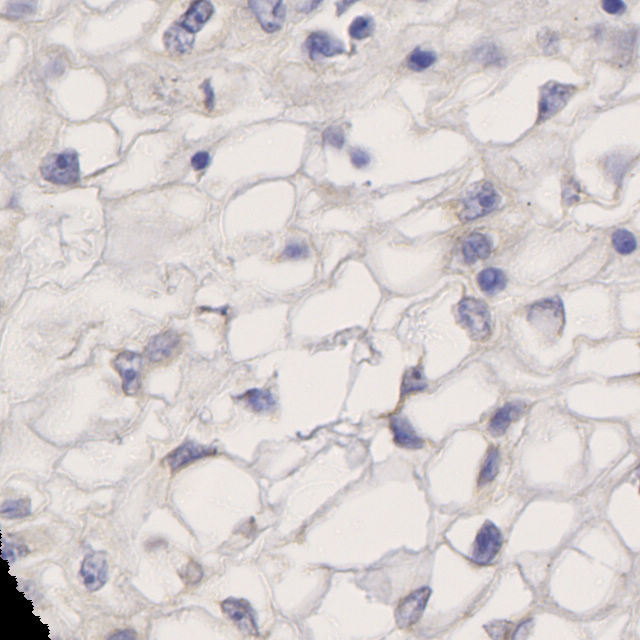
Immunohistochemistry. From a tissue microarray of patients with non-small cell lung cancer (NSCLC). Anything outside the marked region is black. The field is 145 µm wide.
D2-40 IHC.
Tumor cells.